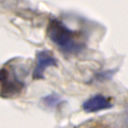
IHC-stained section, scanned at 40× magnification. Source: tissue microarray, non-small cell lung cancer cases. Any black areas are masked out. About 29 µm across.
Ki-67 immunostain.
The region was marked as alveoli.